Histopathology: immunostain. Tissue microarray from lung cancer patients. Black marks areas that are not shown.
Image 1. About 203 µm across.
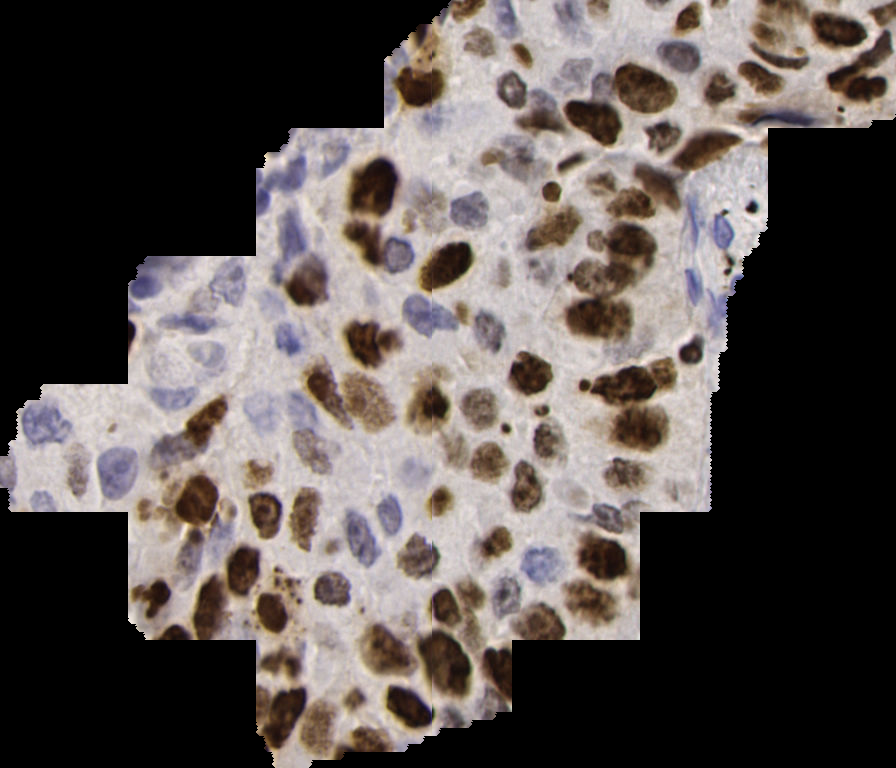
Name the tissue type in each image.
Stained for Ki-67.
Tumor tissue.
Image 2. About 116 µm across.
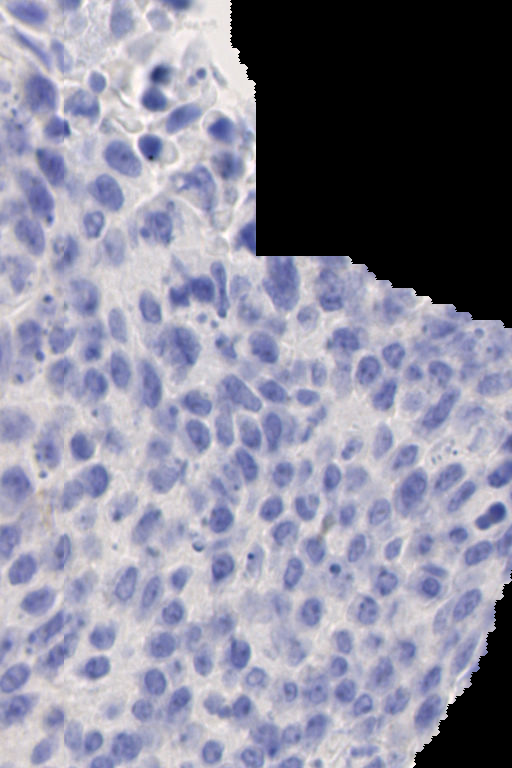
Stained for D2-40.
Tumor tissue.